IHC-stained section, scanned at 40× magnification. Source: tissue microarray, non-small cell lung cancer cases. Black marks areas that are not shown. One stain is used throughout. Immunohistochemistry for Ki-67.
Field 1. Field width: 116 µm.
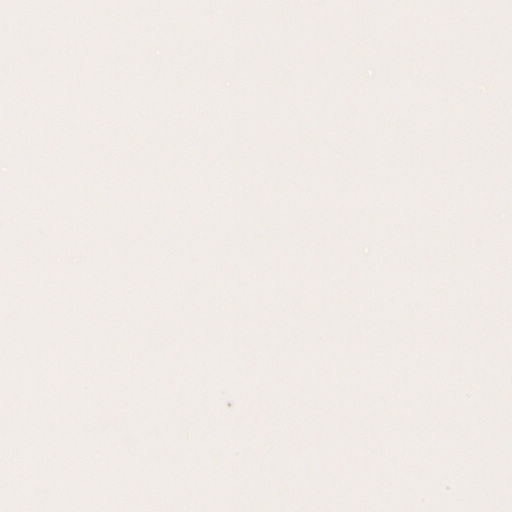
{"tissue": "background"}
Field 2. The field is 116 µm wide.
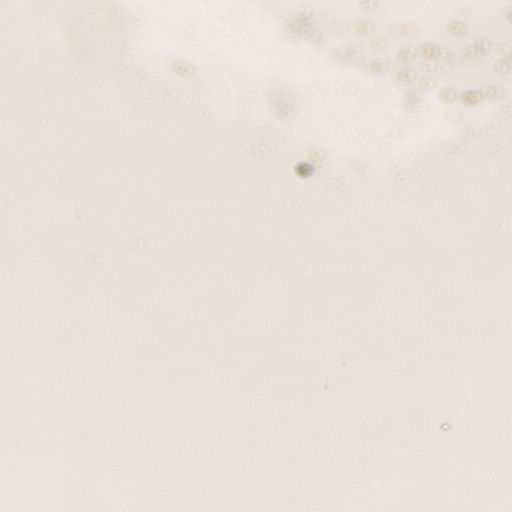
{"tissue": "background"}